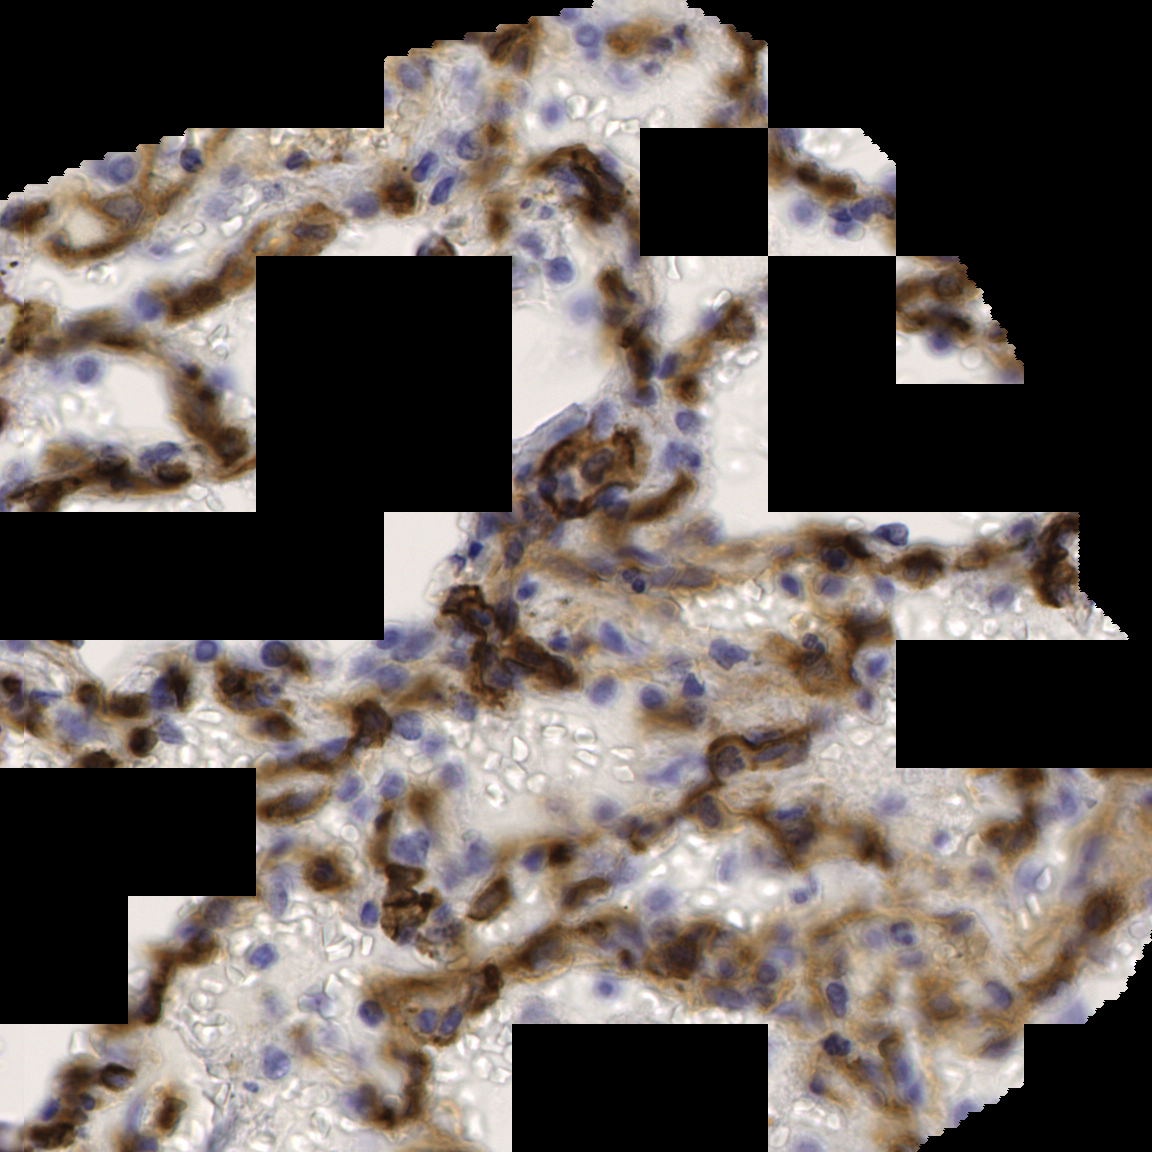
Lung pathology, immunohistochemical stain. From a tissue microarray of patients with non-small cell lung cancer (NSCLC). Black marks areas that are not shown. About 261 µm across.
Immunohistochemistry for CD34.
This field shows alveolar tissue.